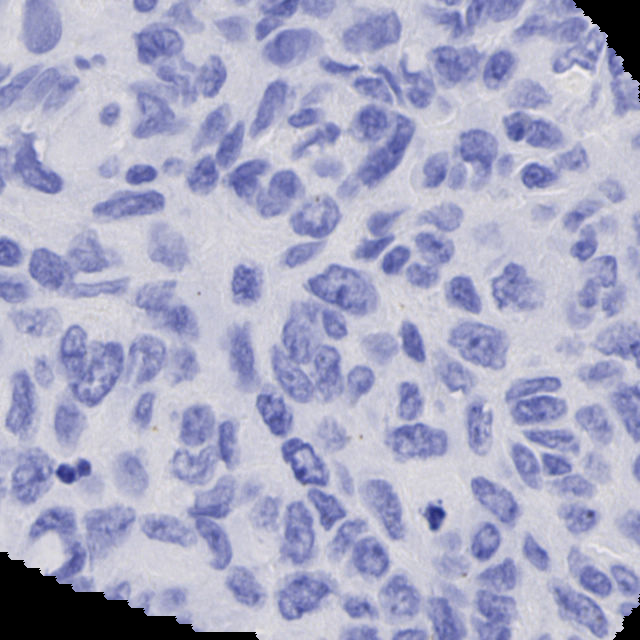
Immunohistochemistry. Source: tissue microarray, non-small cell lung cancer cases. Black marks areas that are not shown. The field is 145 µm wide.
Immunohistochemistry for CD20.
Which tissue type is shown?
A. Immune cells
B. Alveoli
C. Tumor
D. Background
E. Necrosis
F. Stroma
C. Tumor